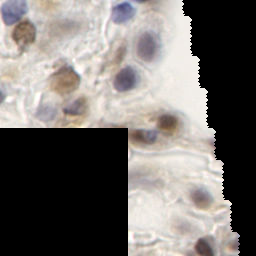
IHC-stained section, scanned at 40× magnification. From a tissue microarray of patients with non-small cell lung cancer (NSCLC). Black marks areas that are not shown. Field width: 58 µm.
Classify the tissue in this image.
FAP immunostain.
Alveolar tissue.